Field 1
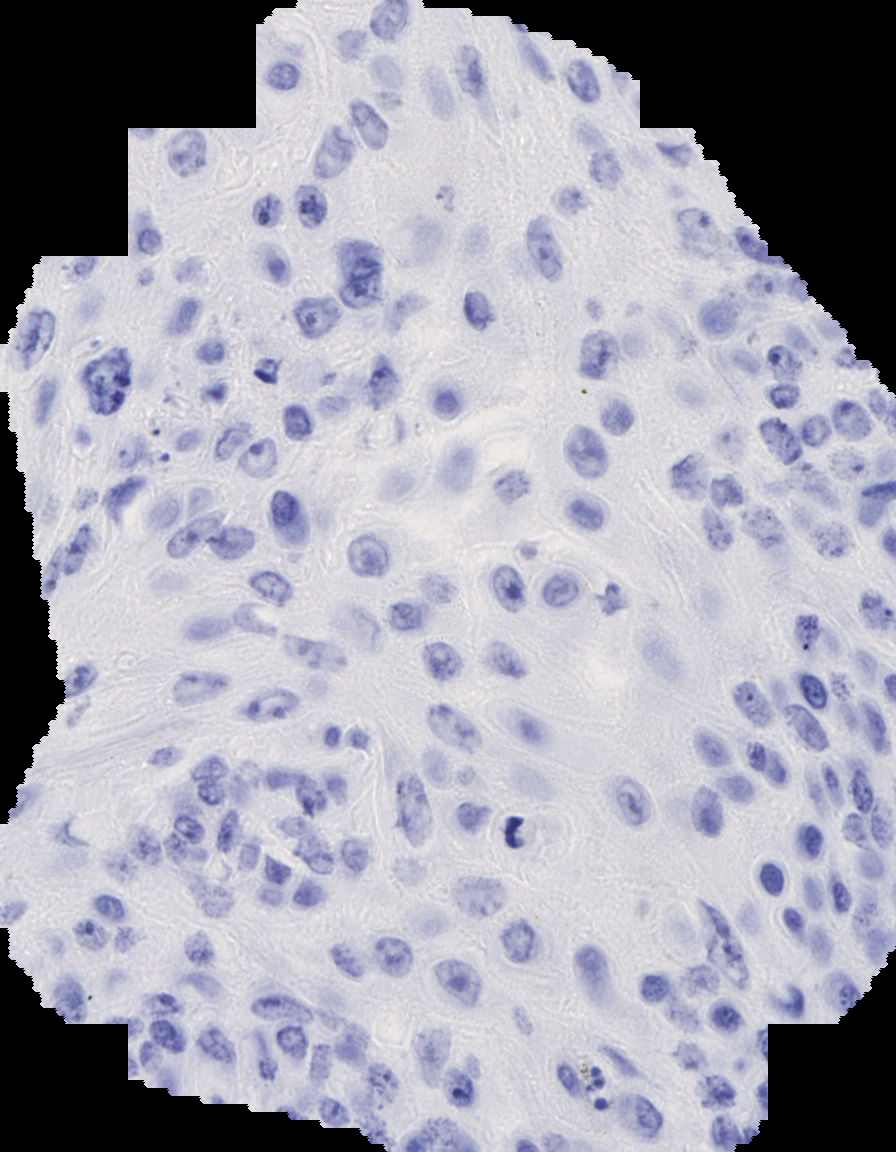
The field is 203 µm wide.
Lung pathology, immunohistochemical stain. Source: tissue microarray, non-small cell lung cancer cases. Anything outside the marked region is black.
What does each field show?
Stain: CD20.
Tumor cells.
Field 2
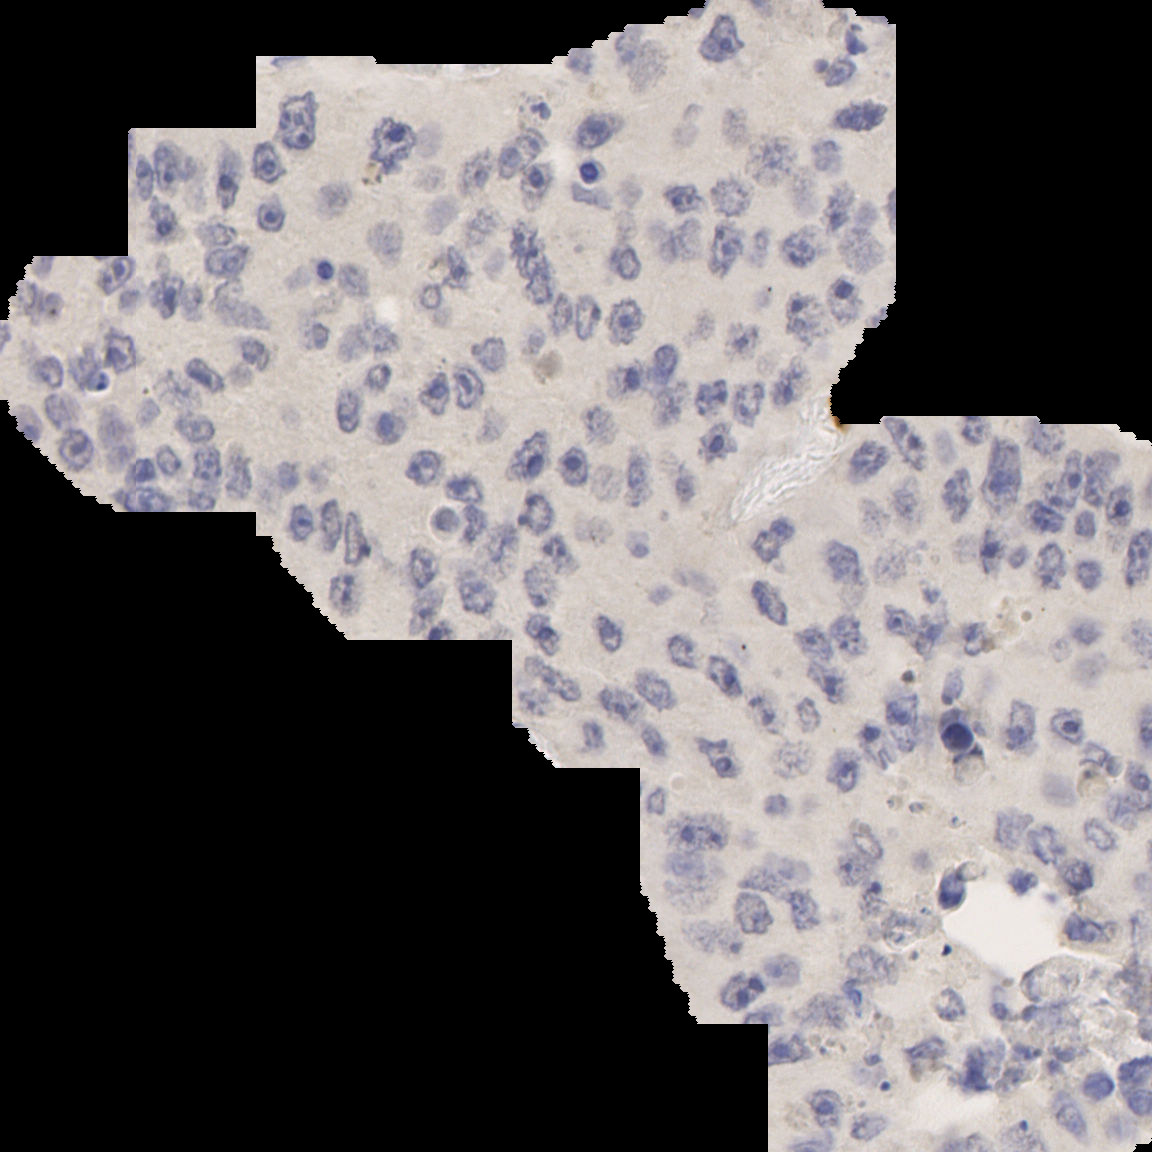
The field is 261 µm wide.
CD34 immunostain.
Tumor cells.
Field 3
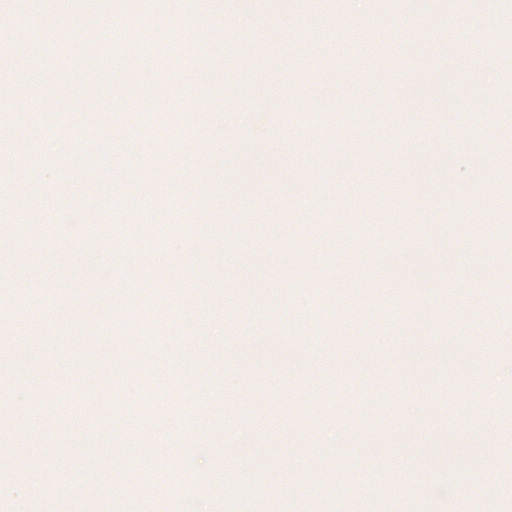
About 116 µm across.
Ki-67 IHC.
Background.